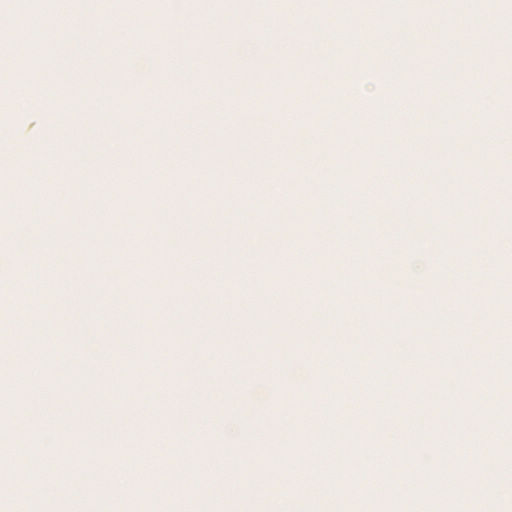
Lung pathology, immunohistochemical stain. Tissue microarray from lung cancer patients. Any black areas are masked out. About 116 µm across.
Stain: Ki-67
Tissue: background